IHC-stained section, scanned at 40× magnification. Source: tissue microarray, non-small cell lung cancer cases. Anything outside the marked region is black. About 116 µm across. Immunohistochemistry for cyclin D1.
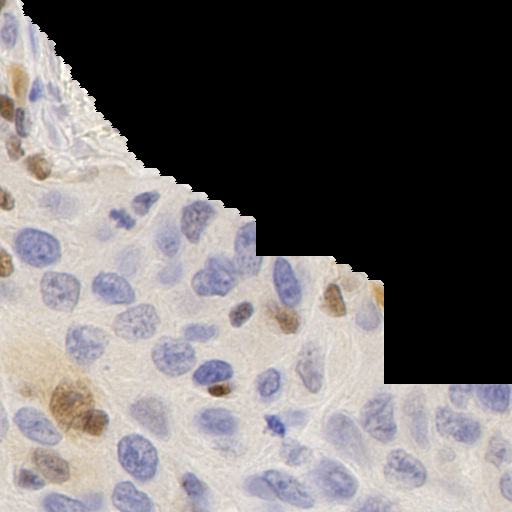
The region was marked as tumor.